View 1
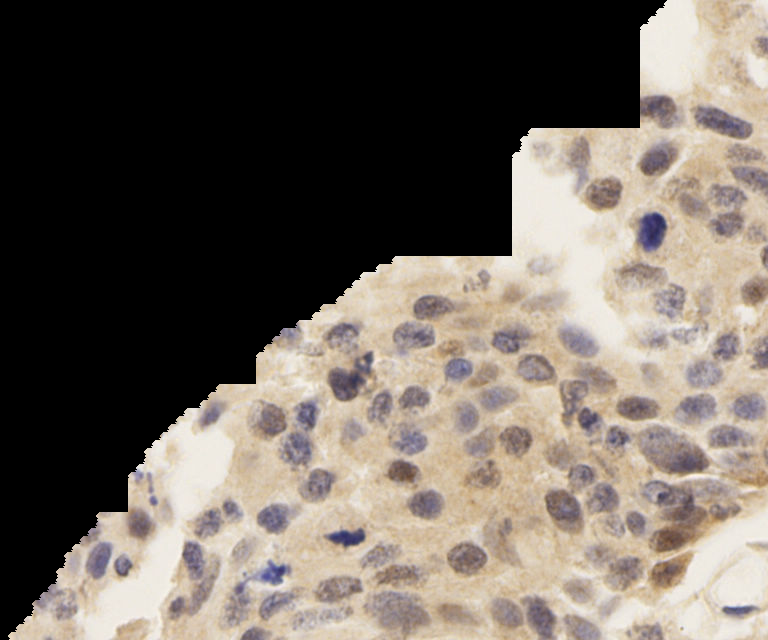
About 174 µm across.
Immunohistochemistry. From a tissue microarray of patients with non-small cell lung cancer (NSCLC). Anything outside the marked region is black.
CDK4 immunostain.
The region was marked as tumor cells.
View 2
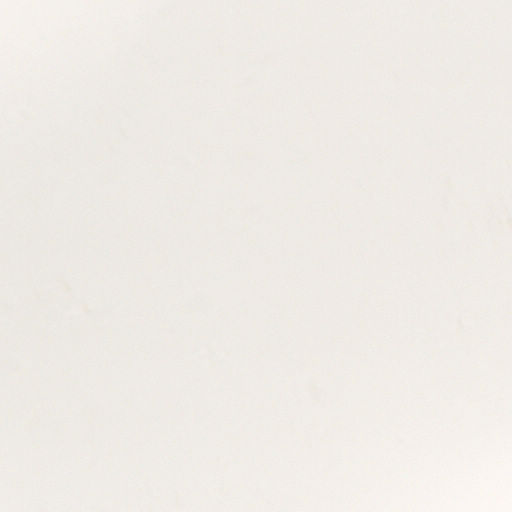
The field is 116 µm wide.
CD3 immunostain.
Tissue type: background.